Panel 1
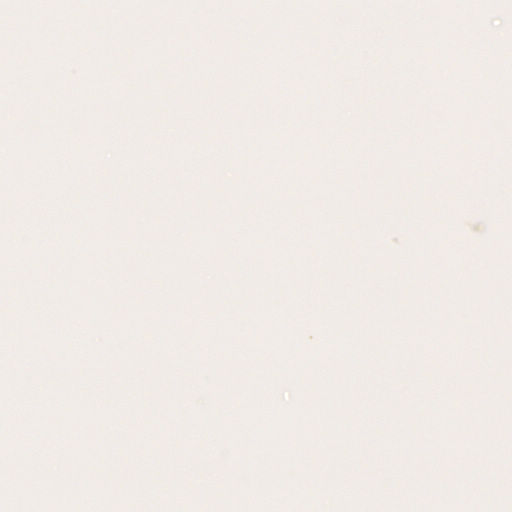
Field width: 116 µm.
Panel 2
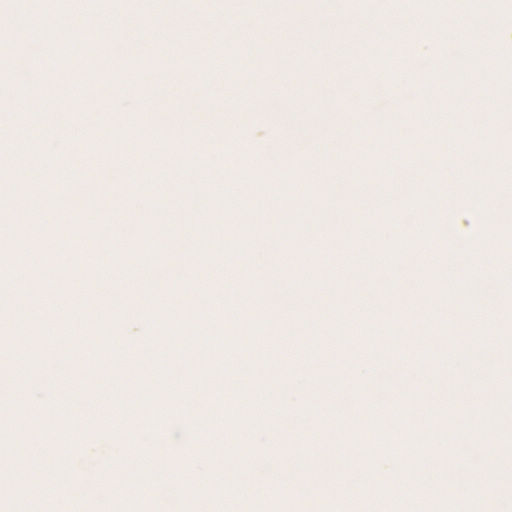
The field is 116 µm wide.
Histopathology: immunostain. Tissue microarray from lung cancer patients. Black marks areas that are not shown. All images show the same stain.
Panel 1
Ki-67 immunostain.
Tissue type: background.
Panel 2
Background.